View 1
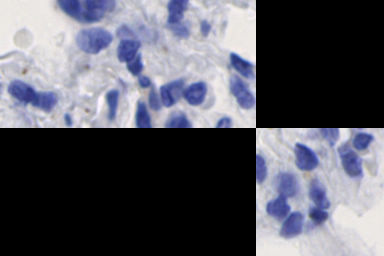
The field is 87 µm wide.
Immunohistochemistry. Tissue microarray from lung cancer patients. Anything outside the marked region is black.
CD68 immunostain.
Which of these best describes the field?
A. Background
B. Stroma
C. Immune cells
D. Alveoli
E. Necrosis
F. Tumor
D. Alveoli
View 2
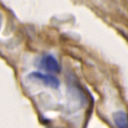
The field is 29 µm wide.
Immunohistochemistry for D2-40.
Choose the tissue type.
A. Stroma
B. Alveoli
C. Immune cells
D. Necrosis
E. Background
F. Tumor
B. Alveoli